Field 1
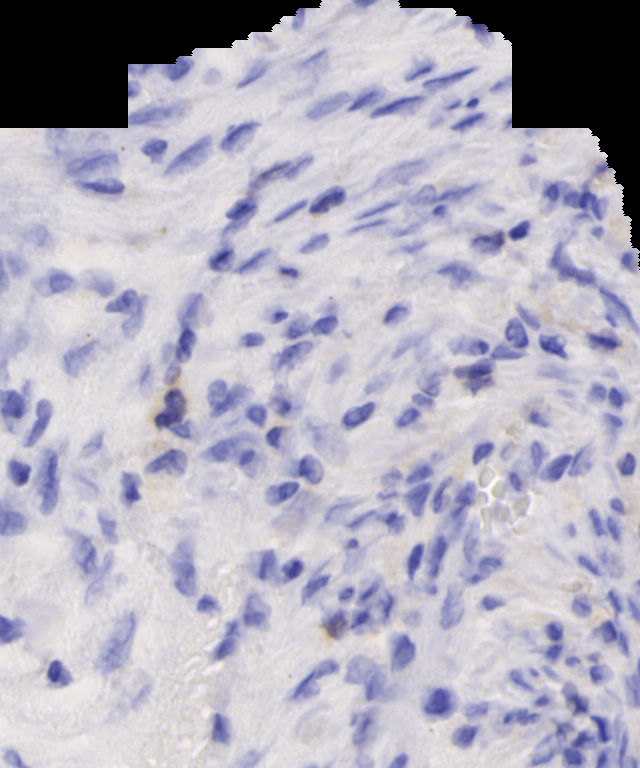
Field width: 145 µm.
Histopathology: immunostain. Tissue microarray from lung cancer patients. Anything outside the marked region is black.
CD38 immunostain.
Predominantly stroma.
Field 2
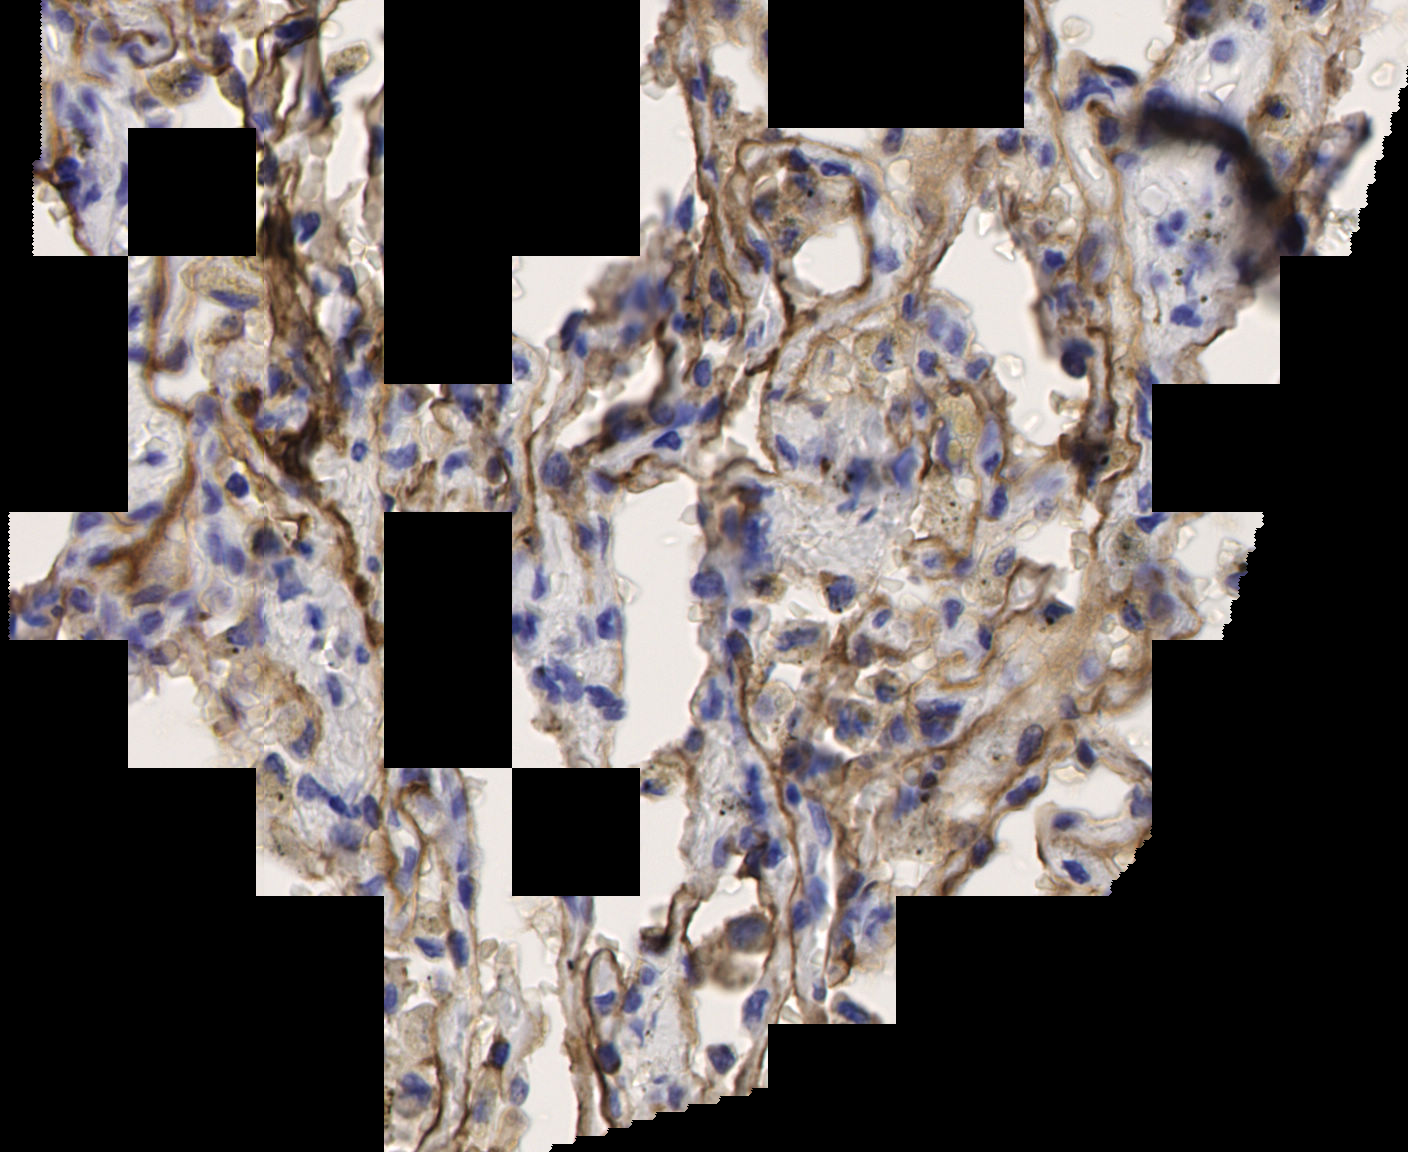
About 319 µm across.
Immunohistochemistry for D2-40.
The region was marked as alveoli.
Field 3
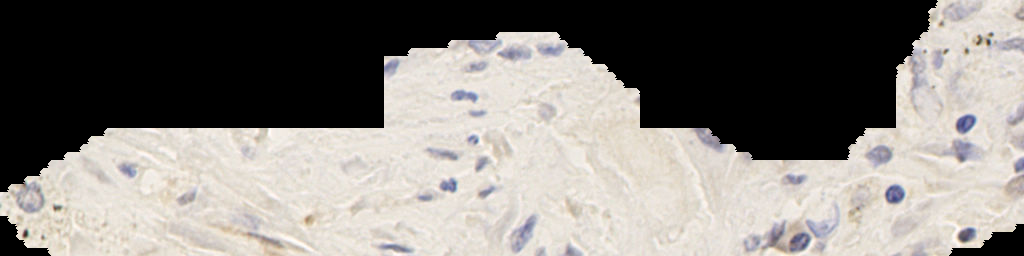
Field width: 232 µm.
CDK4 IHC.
Stroma.
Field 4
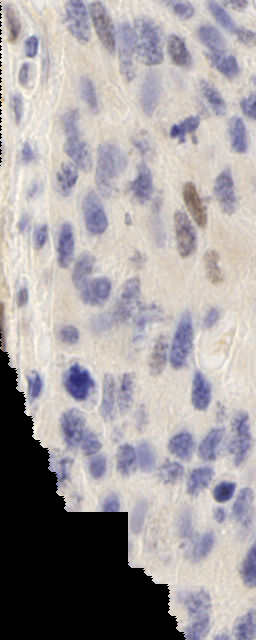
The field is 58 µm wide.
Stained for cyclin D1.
This field shows tumor.